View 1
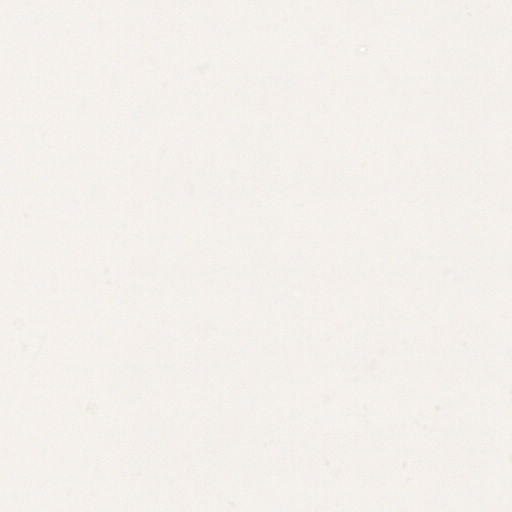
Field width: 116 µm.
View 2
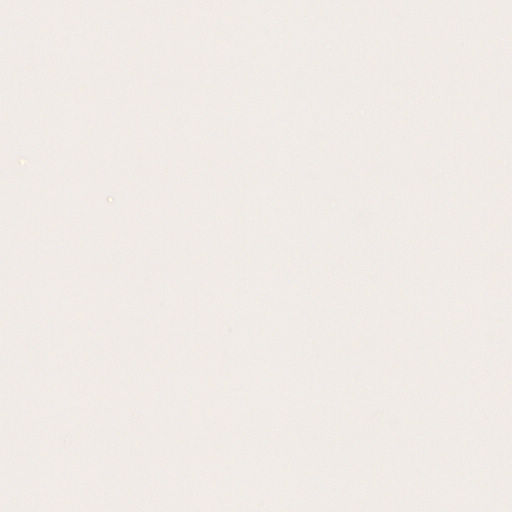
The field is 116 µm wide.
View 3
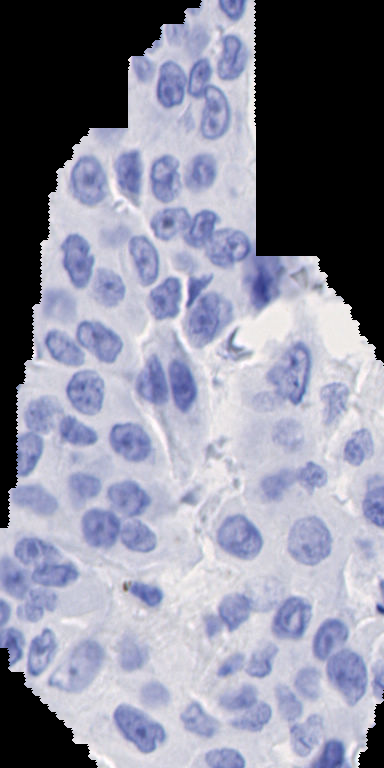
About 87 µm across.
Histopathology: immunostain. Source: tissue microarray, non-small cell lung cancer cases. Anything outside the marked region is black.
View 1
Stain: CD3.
Tissue type: background.
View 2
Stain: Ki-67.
Labeled "background".
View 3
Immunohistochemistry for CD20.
Predominantly tumor cells.